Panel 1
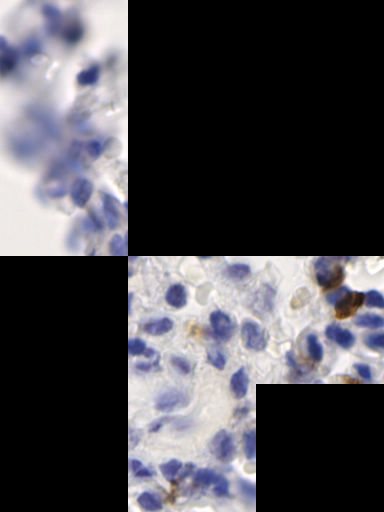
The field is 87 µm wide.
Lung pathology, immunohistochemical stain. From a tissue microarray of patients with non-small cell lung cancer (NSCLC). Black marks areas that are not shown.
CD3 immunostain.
Predominantly alveoli.
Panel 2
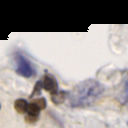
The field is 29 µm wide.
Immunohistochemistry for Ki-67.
This field shows alveoli.